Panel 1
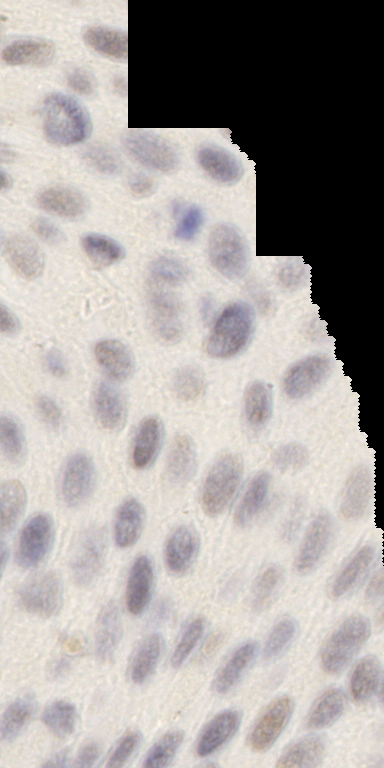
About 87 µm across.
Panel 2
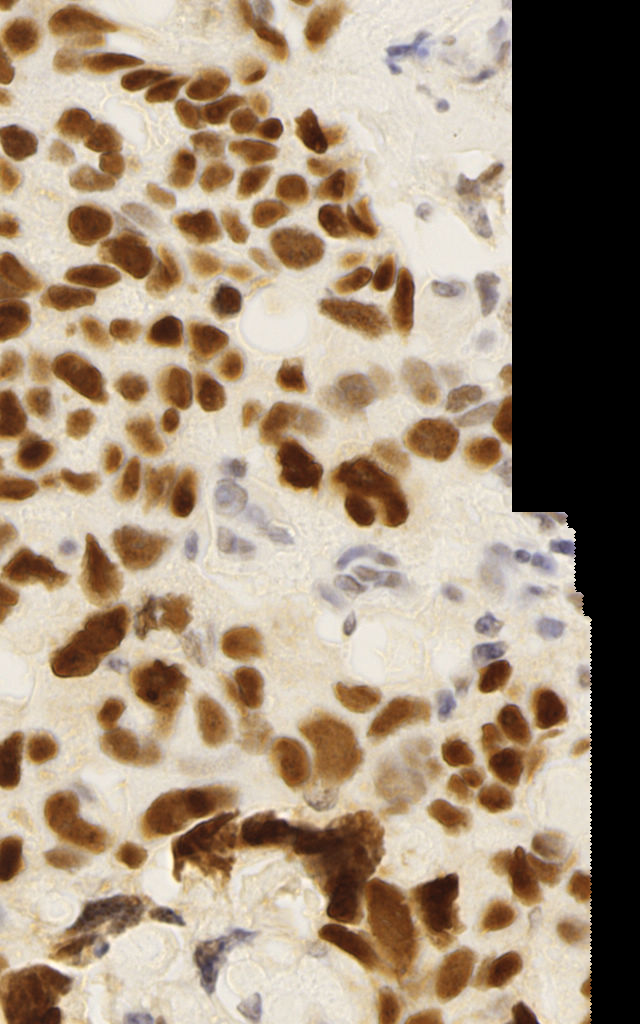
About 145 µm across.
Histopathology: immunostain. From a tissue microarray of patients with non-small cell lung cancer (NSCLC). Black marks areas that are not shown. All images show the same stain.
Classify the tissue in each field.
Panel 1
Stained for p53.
Tumor tissue.
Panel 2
Tumor tissue.